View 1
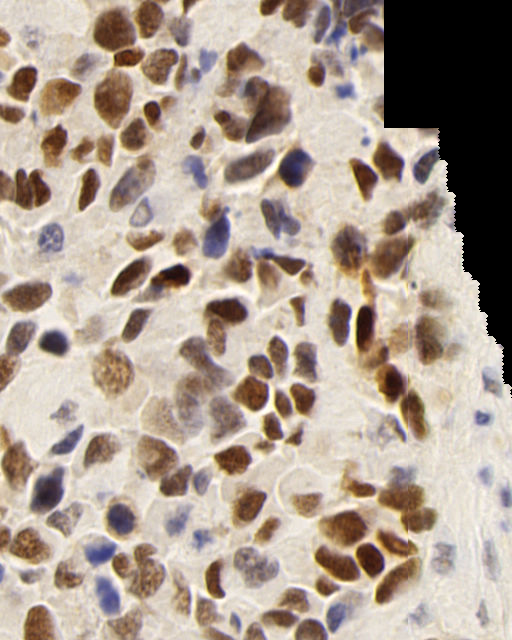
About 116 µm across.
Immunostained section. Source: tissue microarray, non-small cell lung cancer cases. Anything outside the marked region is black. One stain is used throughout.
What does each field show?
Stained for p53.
Tumor cells.
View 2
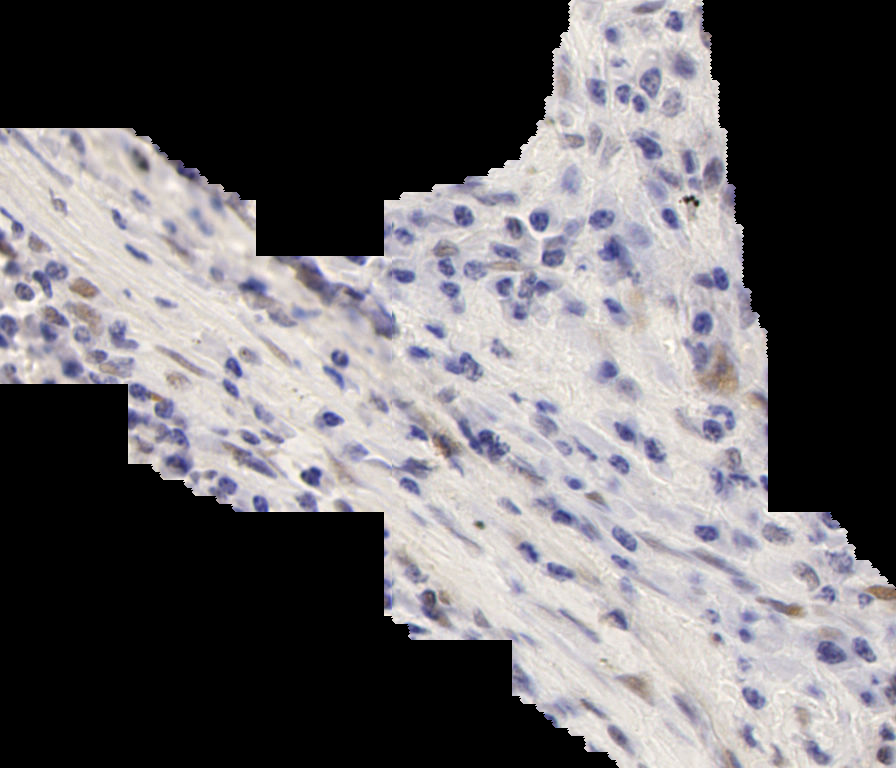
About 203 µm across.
Stroma.
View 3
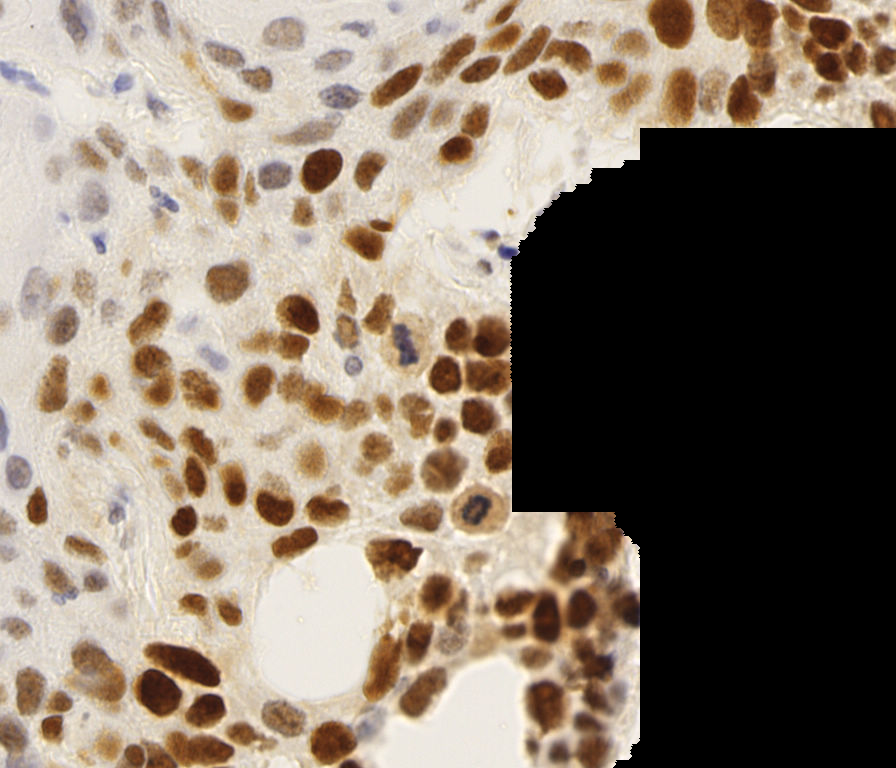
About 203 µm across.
Tumor cells.
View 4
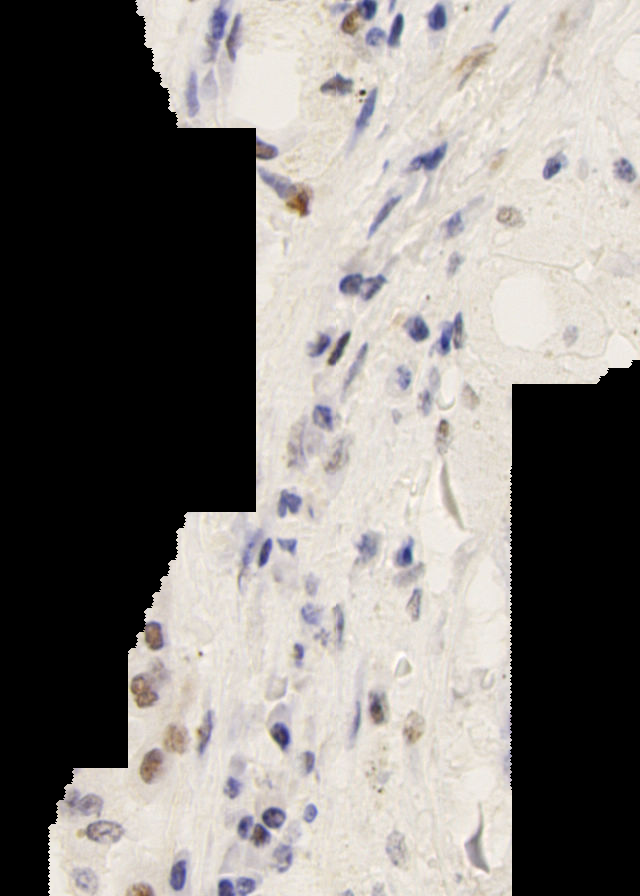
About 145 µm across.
Stroma.